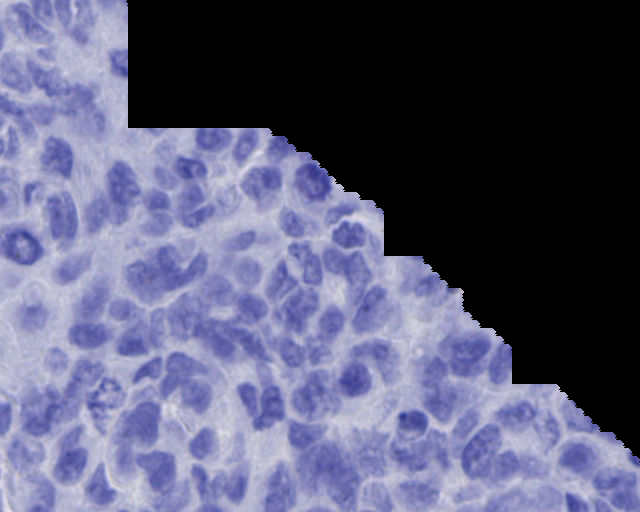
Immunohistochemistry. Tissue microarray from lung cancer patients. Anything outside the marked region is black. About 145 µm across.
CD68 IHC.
The field consists mainly of tumor tissue.